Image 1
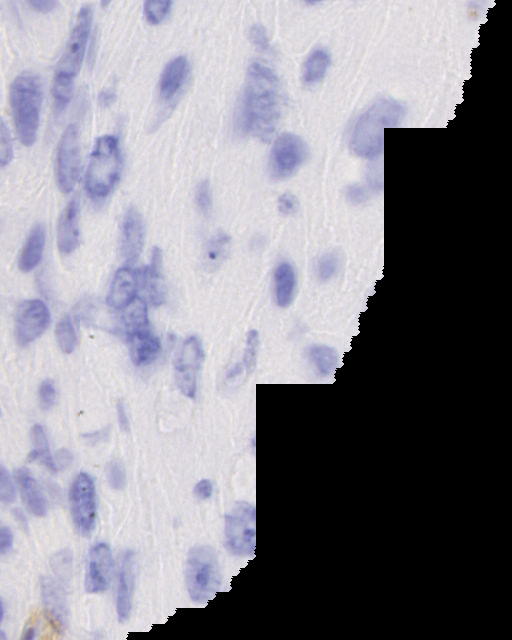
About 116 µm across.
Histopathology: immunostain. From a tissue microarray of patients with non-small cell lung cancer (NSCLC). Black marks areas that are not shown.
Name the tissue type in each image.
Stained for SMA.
Tumor.
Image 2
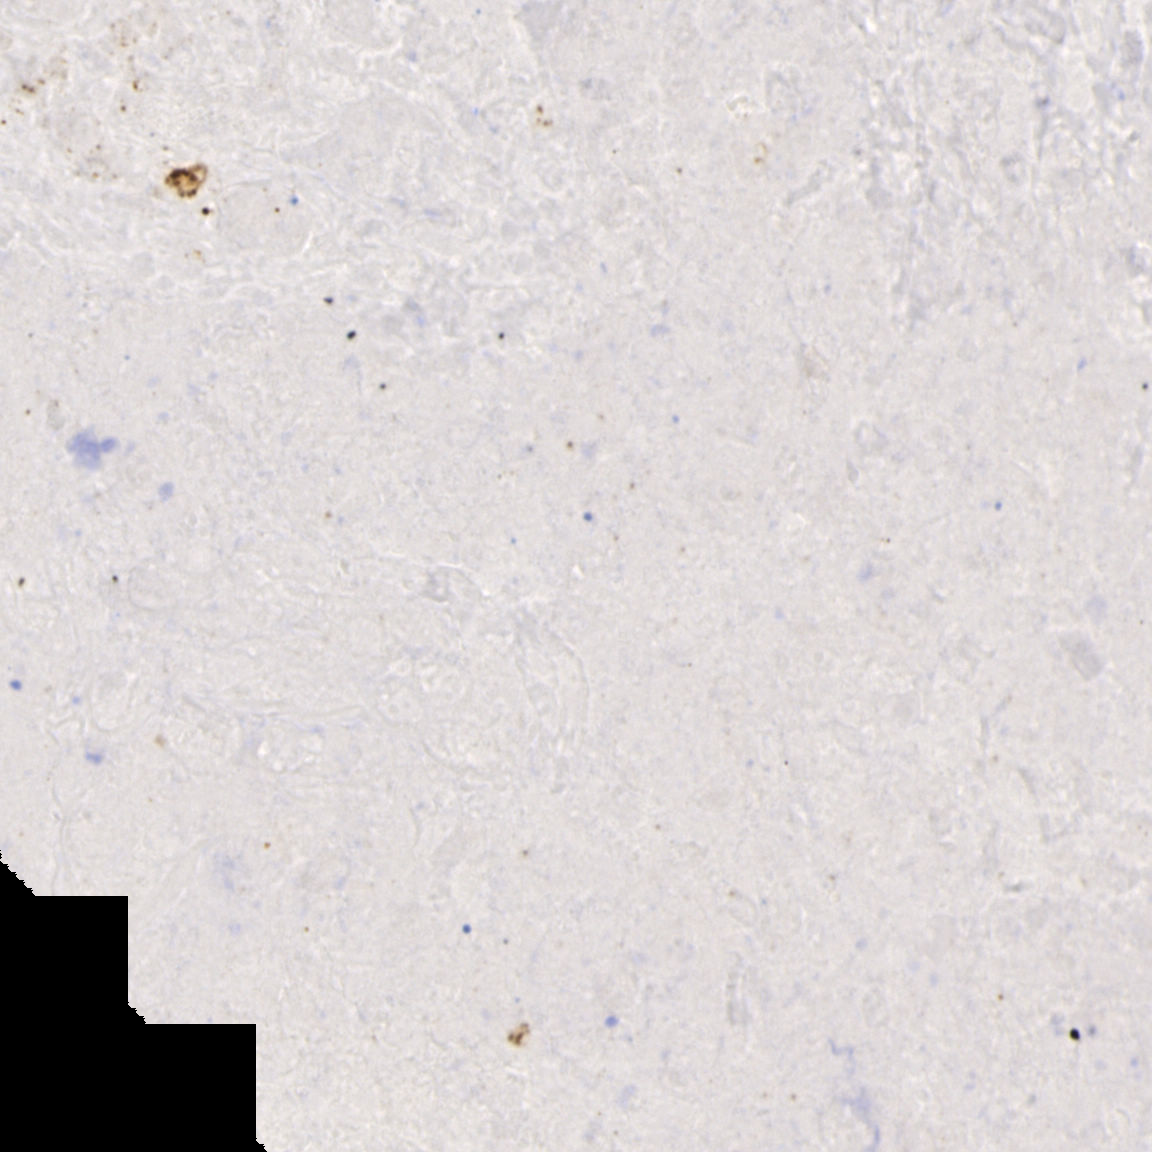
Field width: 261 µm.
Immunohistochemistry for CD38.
Necrosis.
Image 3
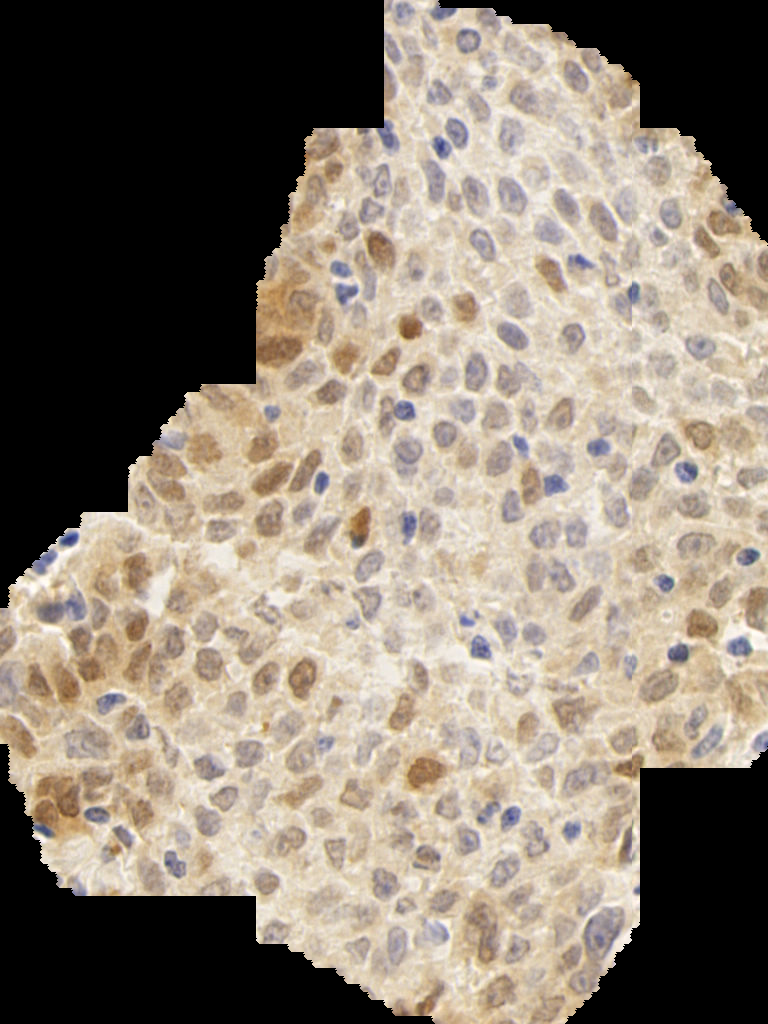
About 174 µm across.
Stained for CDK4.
Tumor.